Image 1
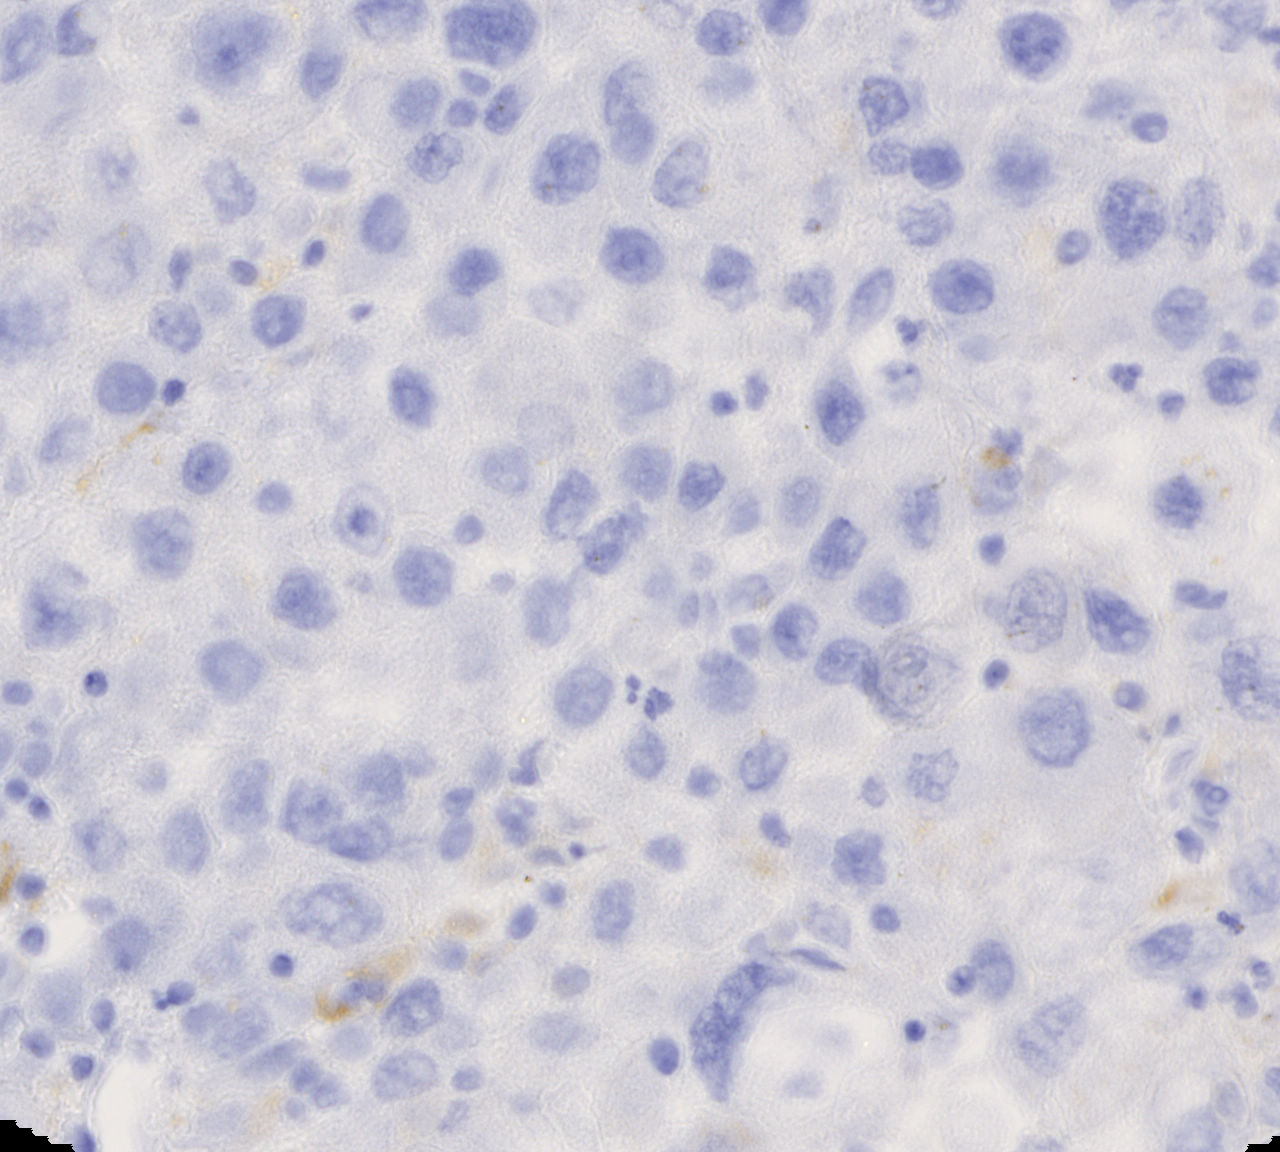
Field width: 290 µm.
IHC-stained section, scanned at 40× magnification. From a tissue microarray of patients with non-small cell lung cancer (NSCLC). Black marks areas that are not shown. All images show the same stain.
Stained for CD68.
Tissue type: tumor tissue.
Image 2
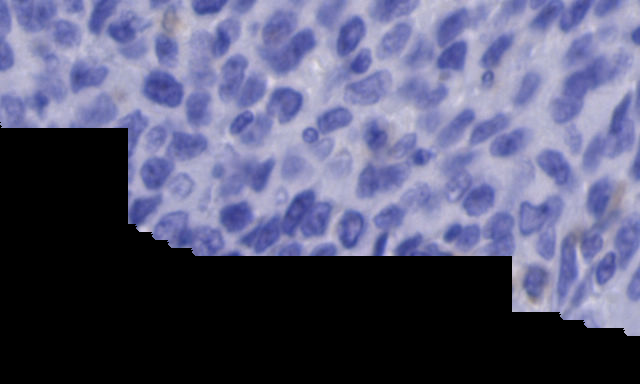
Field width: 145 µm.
This field shows tumor tissue.
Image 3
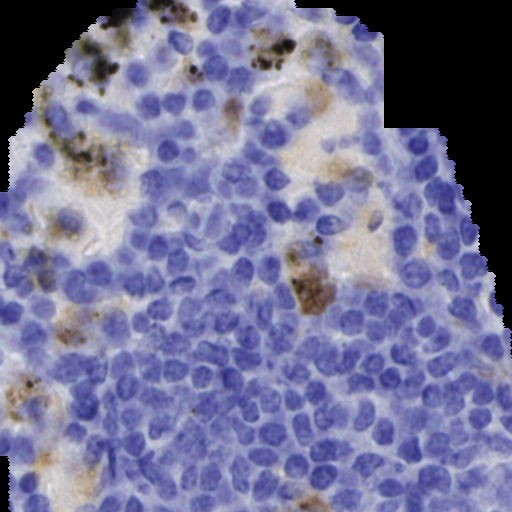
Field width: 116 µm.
Tissue type: immune cells.